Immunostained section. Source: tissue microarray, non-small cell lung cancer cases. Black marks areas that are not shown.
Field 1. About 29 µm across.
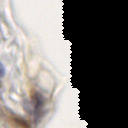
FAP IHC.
The region was marked as alveolar tissue.
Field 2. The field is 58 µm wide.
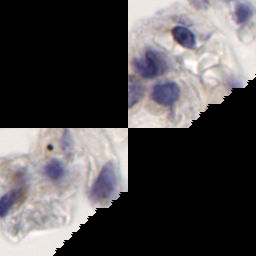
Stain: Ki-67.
The field consists mainly of alveolar tissue.
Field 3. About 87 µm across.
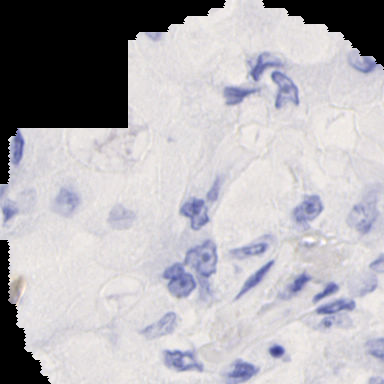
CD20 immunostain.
Tissue type: tumor tissue.